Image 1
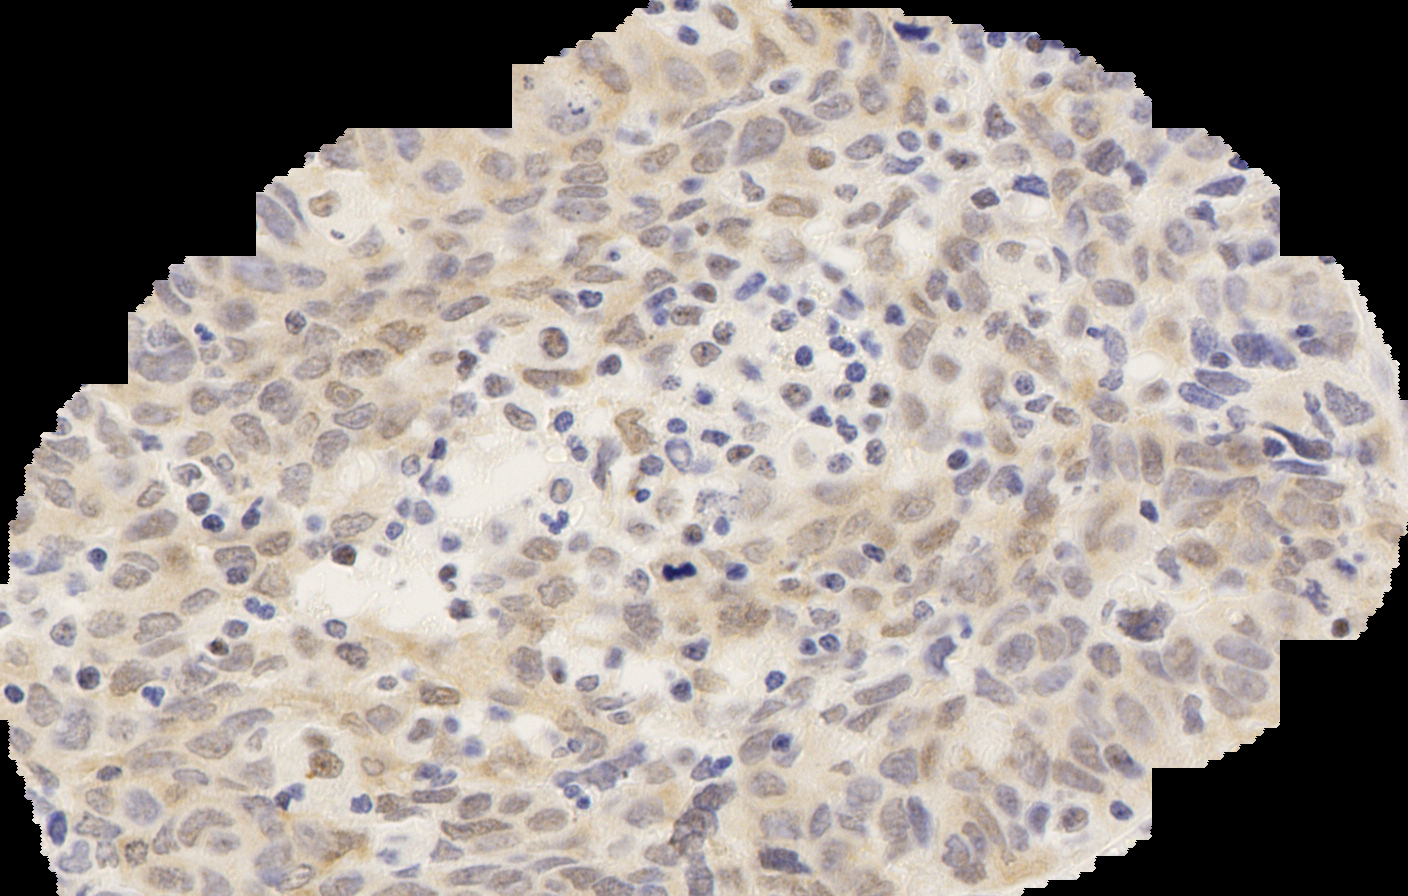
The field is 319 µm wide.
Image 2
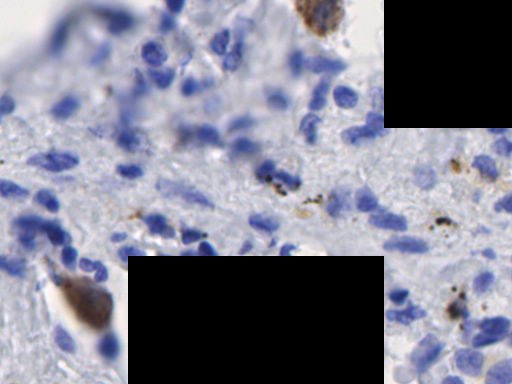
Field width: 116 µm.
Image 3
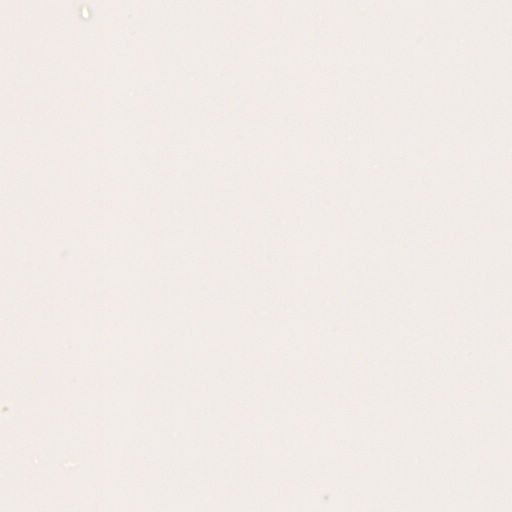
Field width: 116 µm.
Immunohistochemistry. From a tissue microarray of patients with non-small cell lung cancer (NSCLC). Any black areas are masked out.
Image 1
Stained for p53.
{"tissue": "tumor"}
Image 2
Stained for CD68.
{"tissue": "alveoli"}
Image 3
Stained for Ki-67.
{"tissue": "background"}